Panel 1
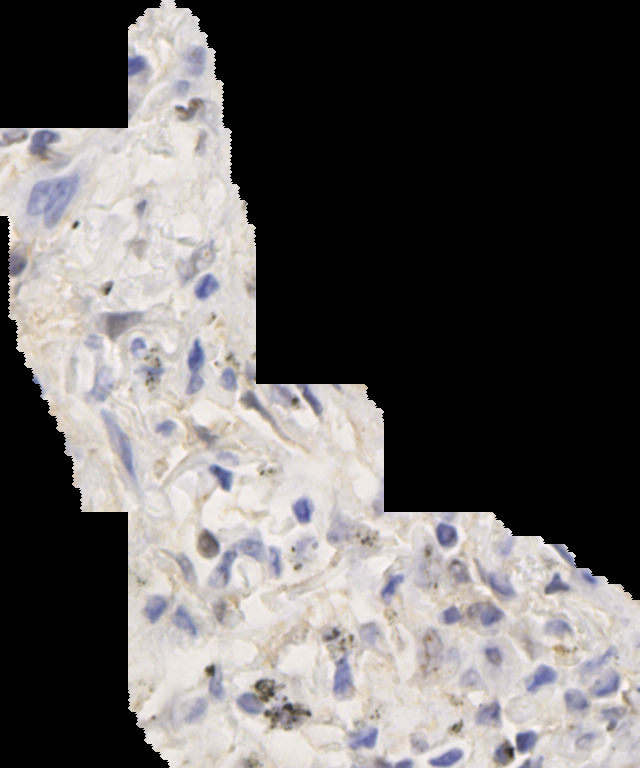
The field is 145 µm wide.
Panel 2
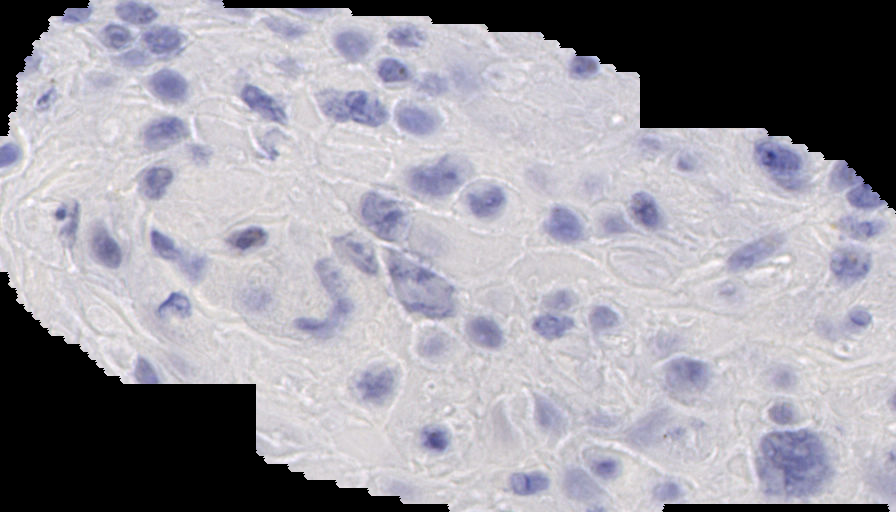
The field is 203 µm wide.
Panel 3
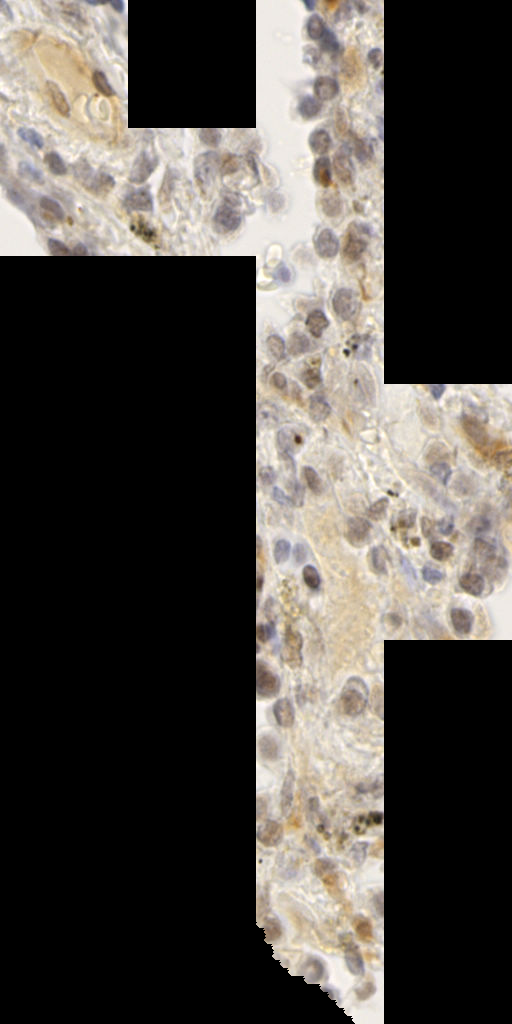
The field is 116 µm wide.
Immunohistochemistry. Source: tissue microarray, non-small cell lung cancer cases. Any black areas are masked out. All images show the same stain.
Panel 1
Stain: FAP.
This field shows stroma.
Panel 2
The region was marked as tumor.
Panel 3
Tissue type: alveolar tissue.